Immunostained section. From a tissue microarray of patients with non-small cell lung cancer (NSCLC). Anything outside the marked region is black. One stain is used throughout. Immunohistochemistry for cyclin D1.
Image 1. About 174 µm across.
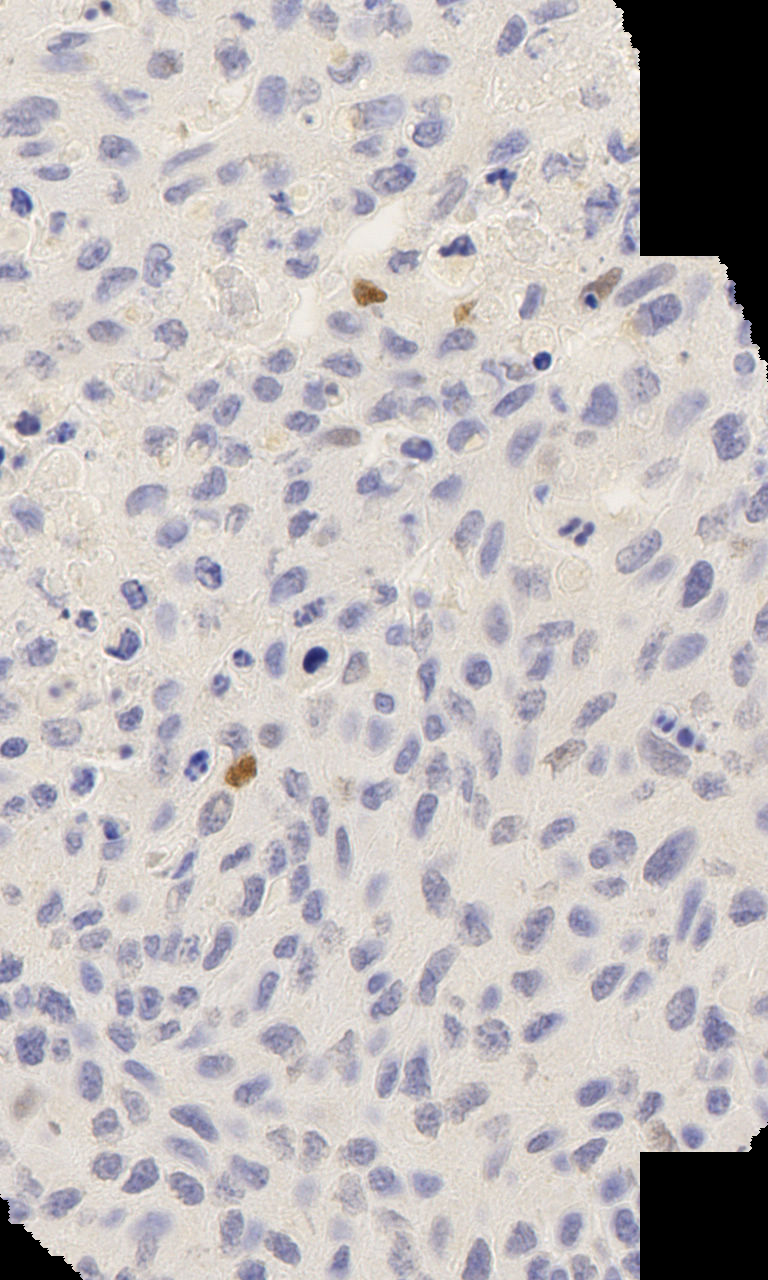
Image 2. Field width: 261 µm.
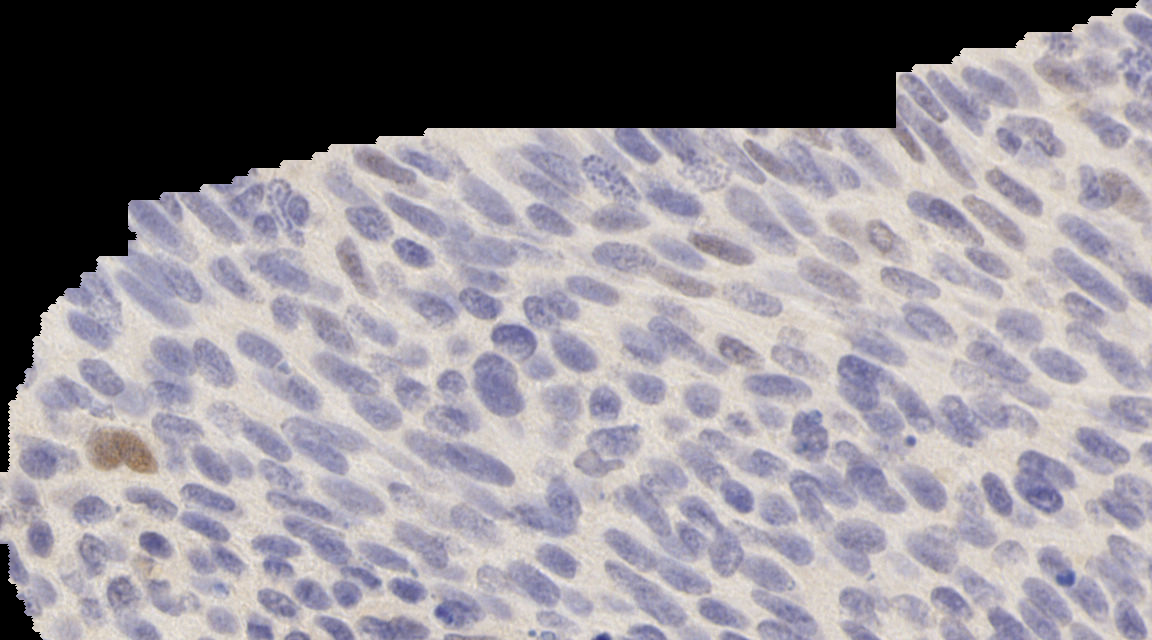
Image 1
Tumor cells.
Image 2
Tumor cells.